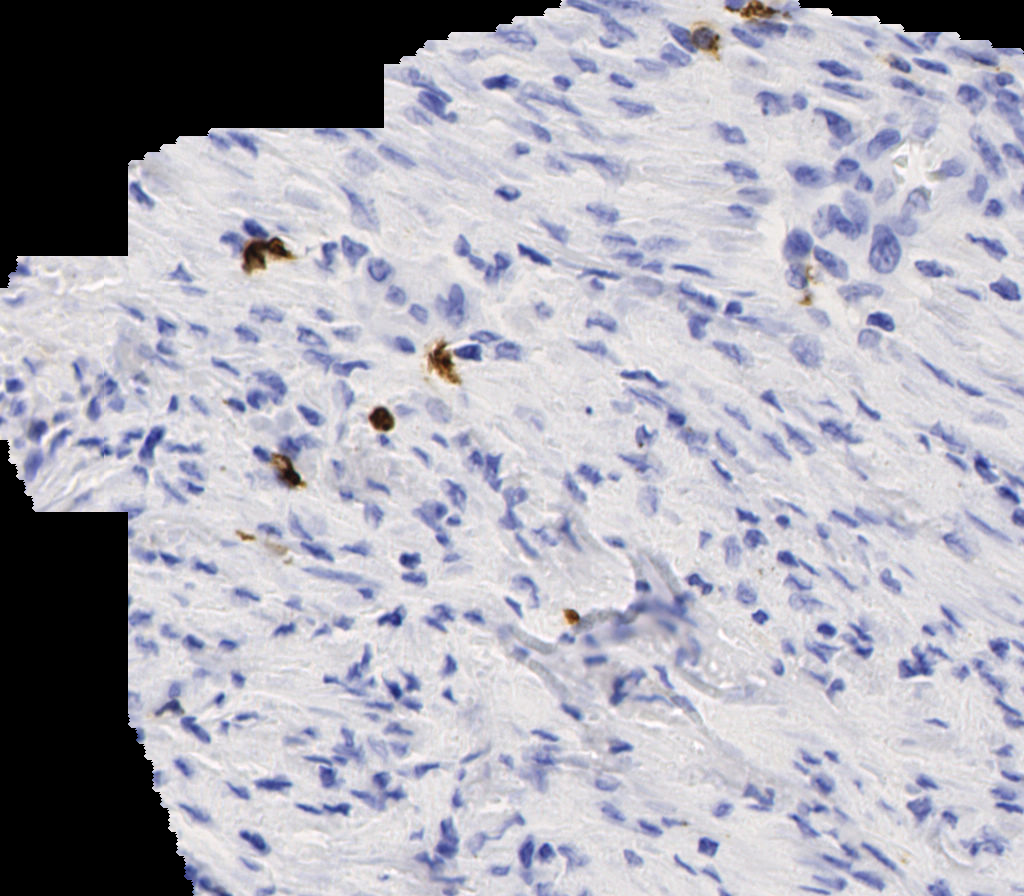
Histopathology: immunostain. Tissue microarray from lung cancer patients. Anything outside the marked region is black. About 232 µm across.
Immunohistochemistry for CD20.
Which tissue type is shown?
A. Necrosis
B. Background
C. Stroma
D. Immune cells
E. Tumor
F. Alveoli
C. Stroma